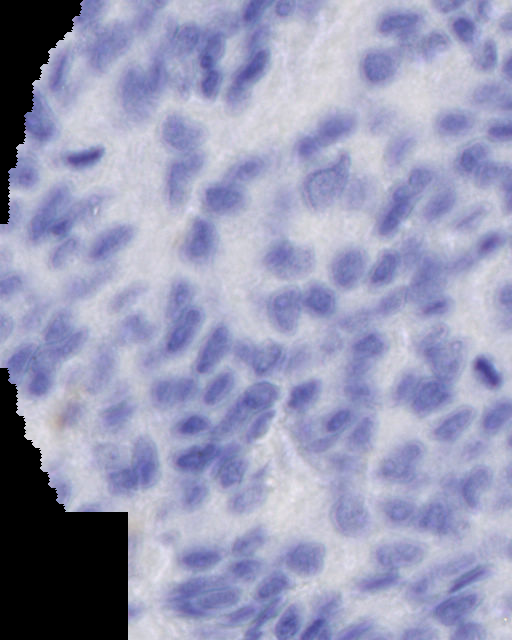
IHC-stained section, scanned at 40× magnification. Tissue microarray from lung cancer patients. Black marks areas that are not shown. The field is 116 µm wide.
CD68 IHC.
The field consists mainly of tumor tissue.